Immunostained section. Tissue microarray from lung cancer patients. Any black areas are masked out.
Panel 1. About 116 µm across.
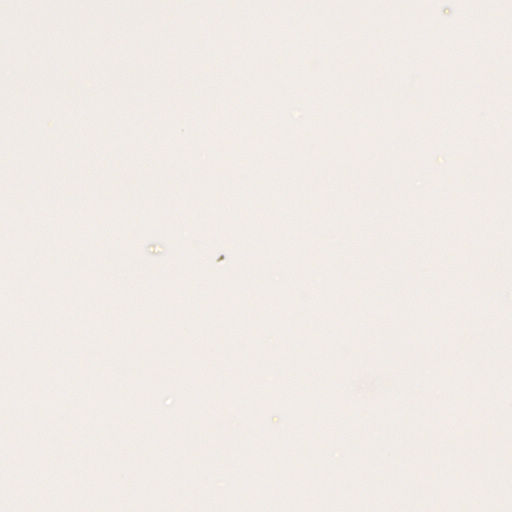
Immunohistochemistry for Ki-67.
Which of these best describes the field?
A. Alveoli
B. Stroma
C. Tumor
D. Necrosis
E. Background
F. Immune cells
E. Background
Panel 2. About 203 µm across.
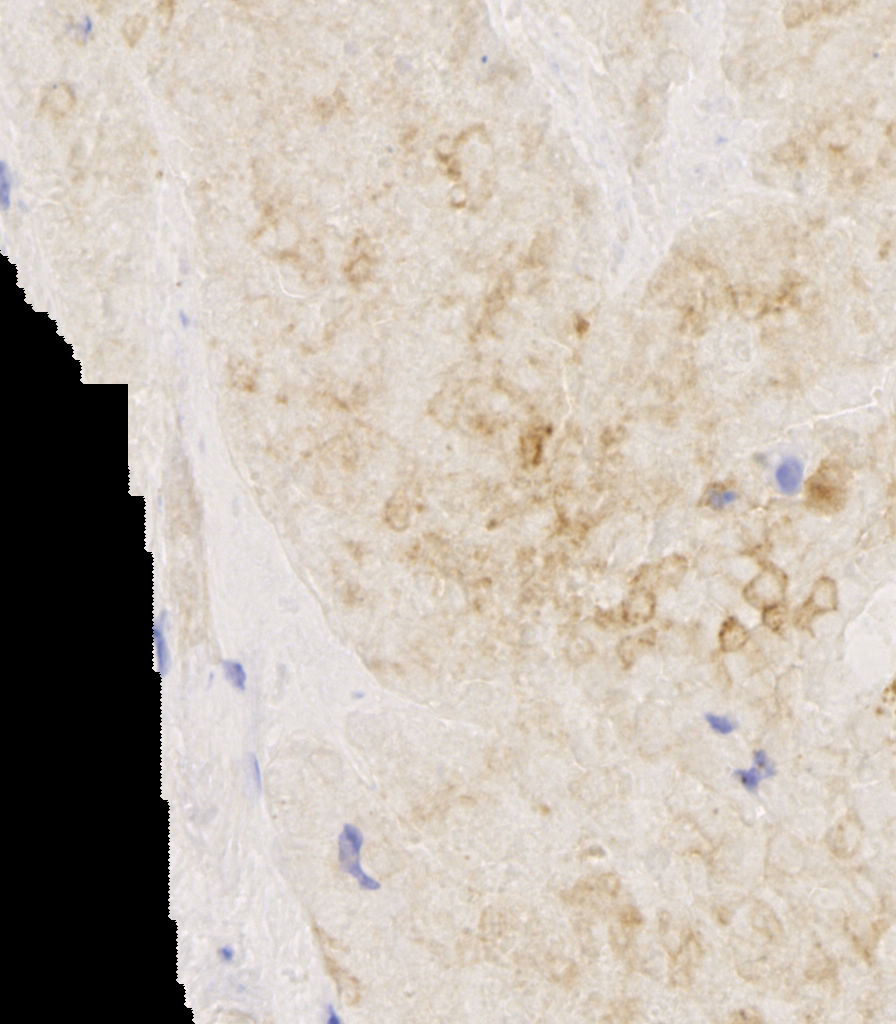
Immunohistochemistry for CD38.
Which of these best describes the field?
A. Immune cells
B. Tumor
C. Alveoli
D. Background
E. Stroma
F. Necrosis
F. Necrosis